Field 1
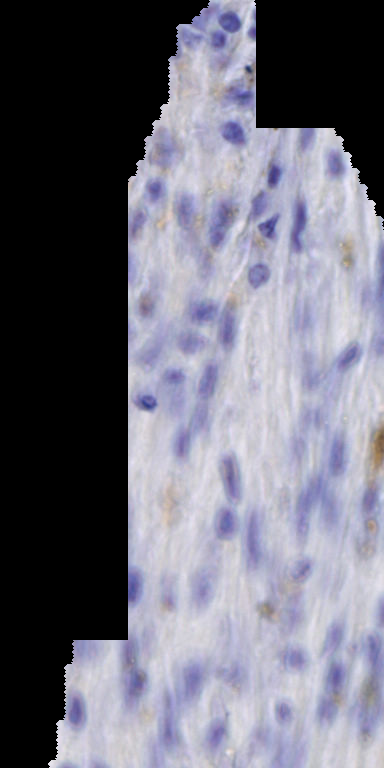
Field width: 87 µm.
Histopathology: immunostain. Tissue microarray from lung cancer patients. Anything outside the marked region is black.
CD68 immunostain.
The field consists mainly of stromal tissue.
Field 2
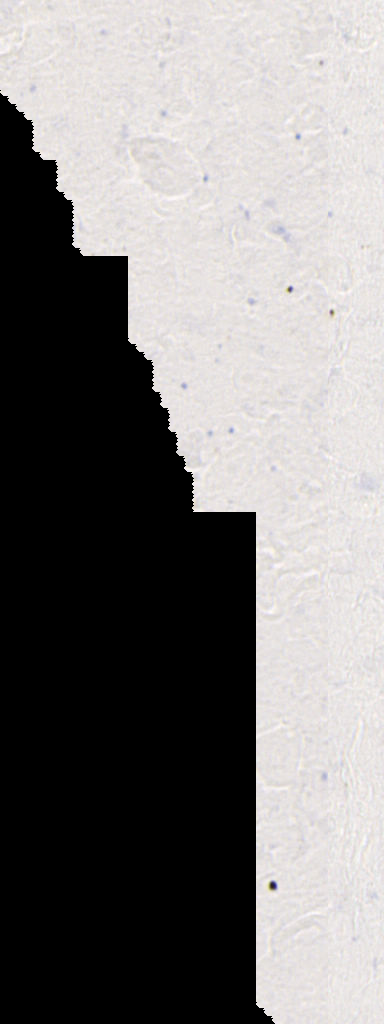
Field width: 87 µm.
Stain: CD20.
Tissue type: necrotic tissue.
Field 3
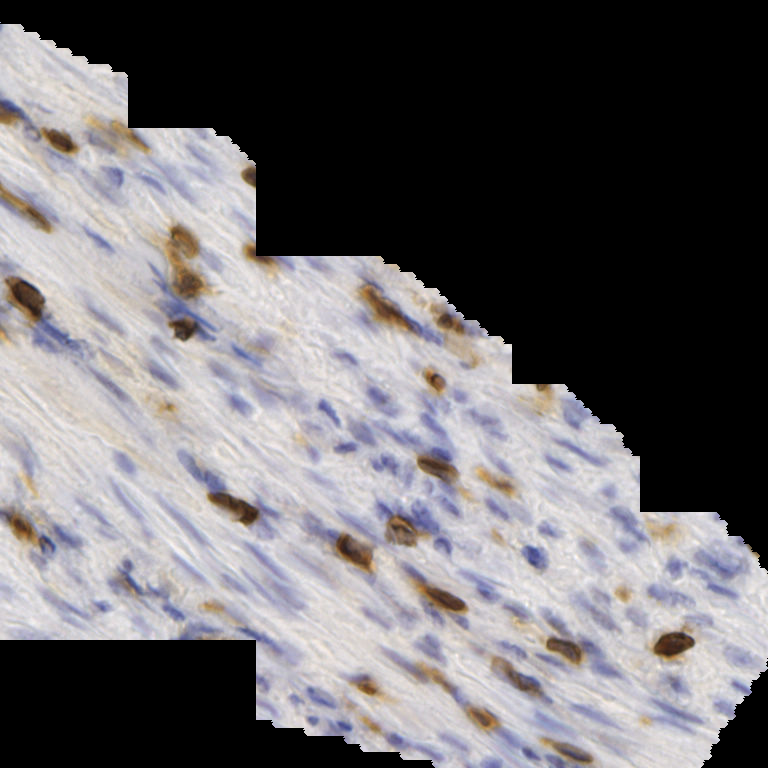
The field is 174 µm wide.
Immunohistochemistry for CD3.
The region was marked as stromal tissue.
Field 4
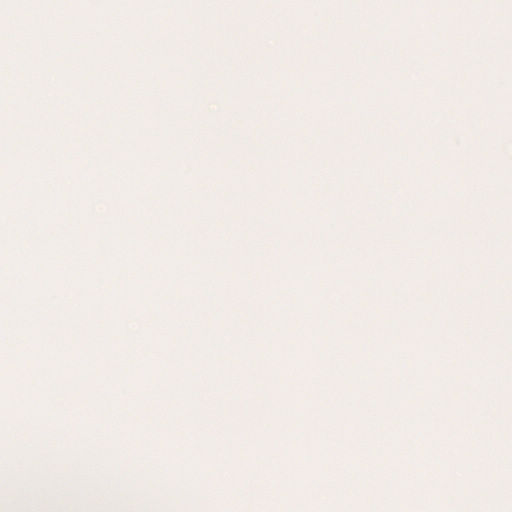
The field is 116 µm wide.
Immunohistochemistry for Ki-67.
Tissue type: background.
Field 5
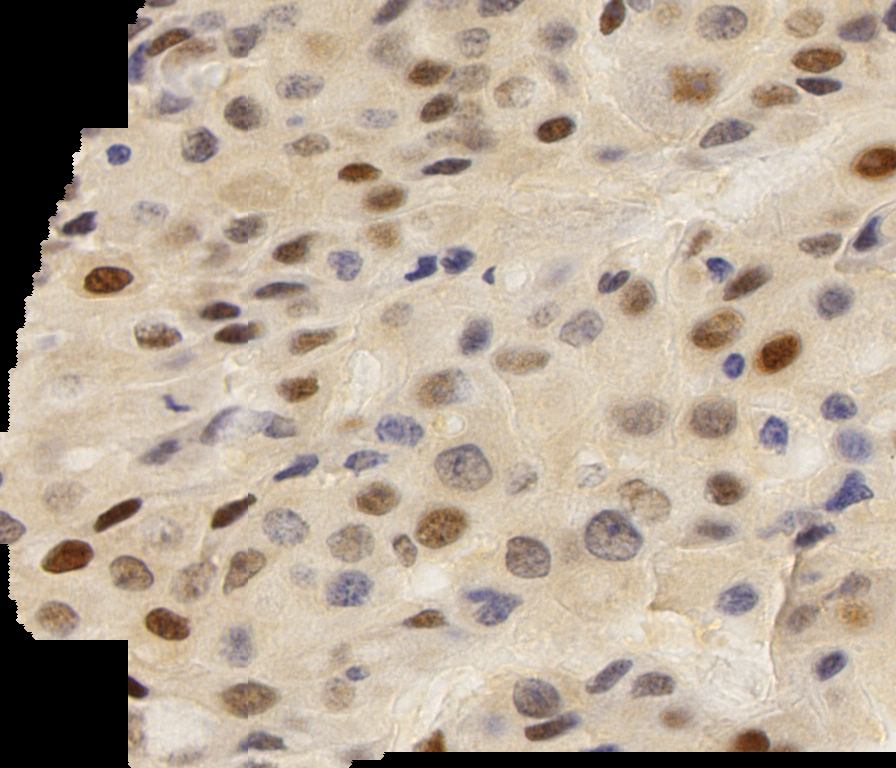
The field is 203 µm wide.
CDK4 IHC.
The region was marked as tumor tissue.
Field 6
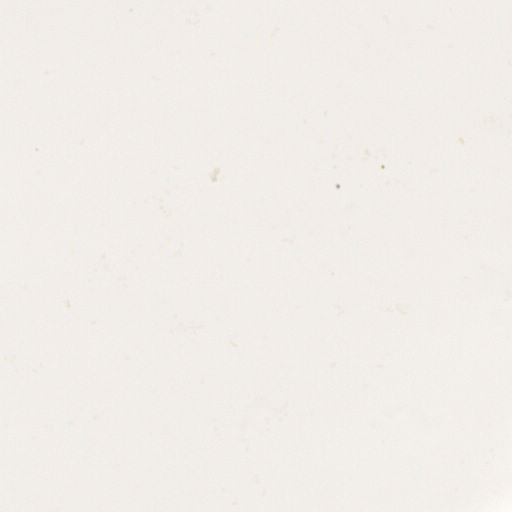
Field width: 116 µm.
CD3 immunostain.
Background.